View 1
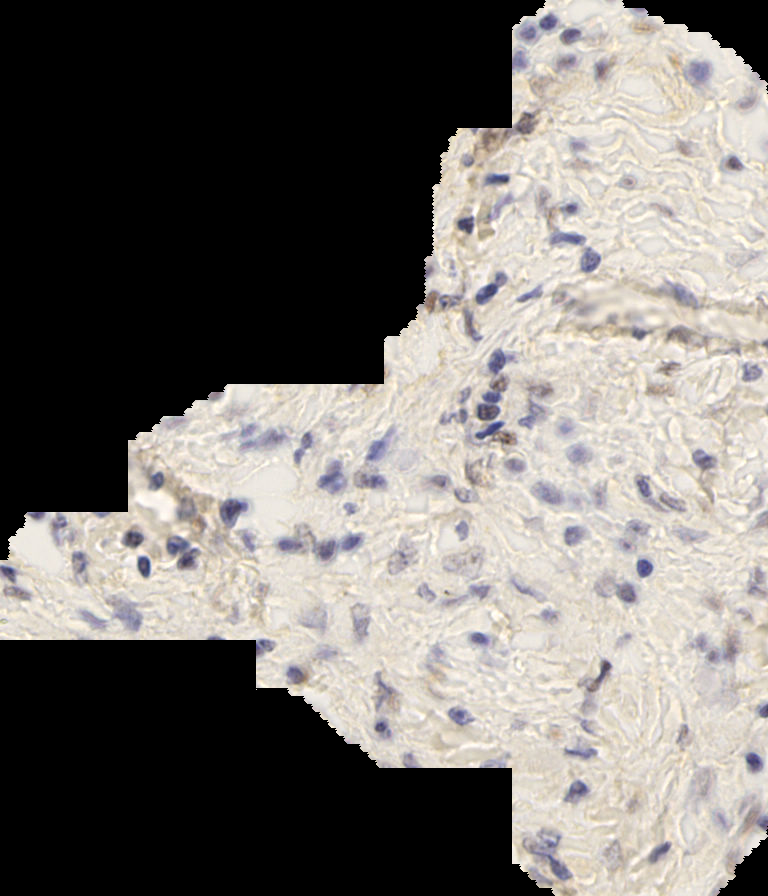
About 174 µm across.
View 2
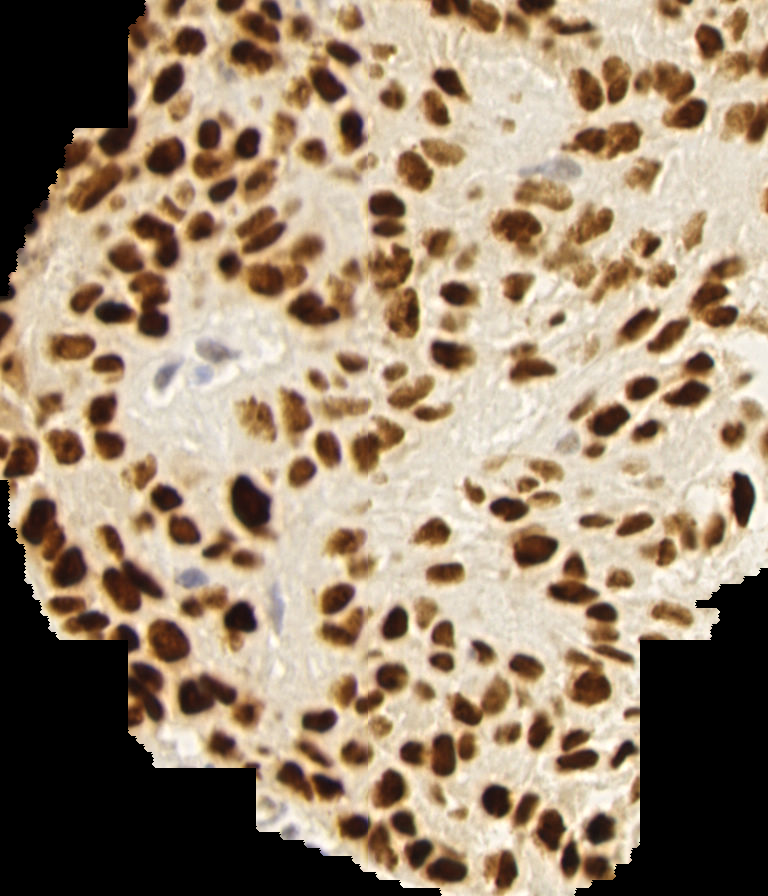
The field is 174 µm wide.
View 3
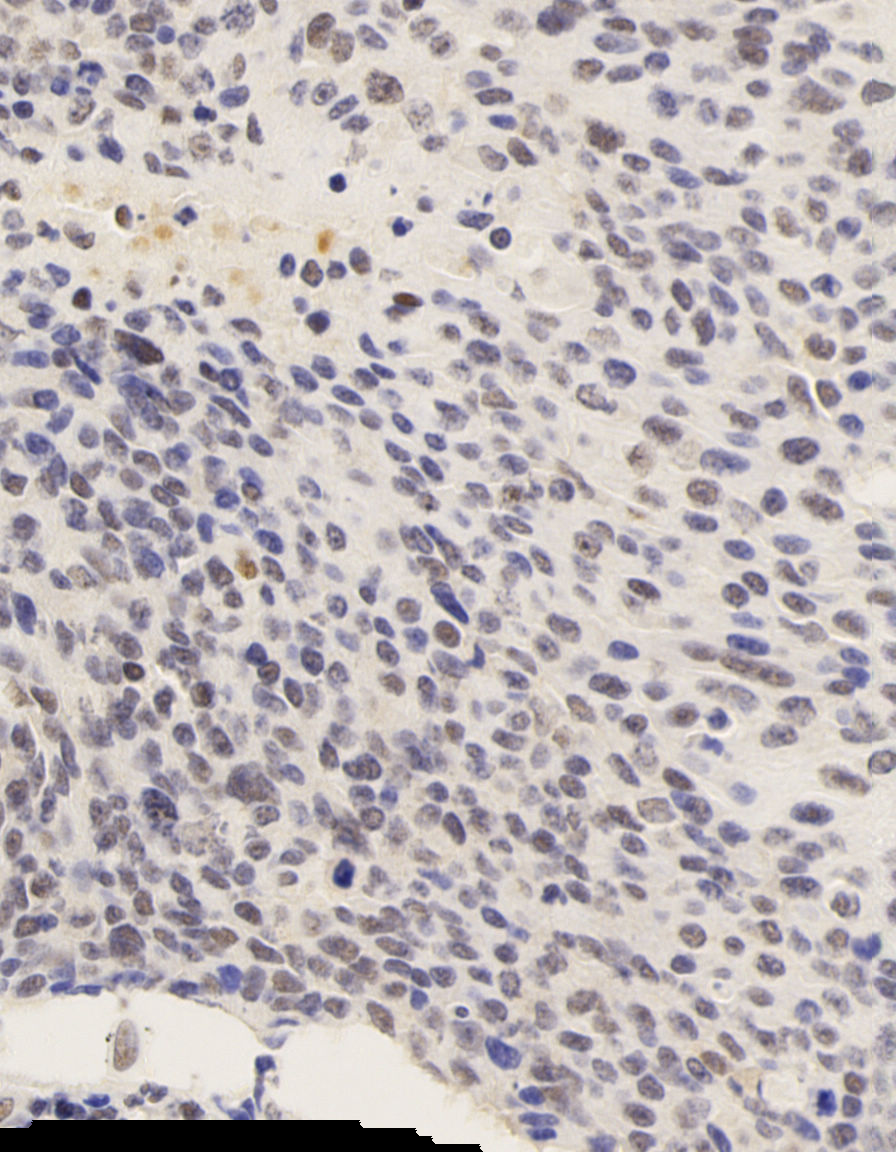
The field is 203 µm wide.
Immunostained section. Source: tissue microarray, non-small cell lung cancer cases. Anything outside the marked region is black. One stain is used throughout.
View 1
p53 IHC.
The region was marked as stroma.
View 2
The region was marked as tumor cells.
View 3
The field consists mainly of tumor cells.